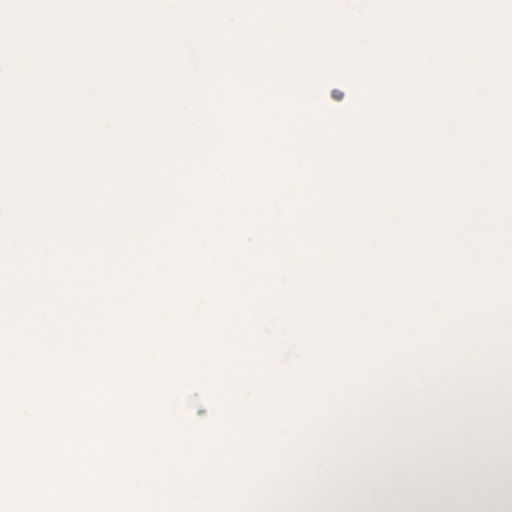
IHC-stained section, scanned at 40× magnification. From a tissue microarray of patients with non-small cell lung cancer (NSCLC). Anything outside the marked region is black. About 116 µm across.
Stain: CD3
Tissue: background